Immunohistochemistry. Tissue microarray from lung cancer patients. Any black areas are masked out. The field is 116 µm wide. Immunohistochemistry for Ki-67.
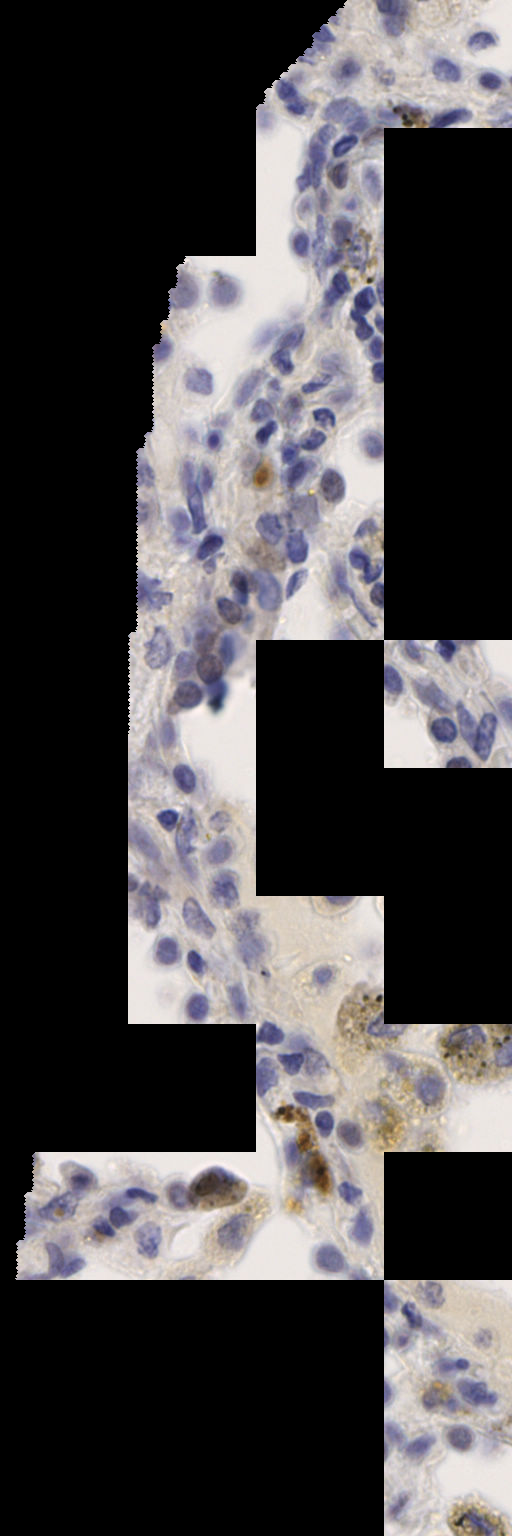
The field consists mainly of alveolar tissue.